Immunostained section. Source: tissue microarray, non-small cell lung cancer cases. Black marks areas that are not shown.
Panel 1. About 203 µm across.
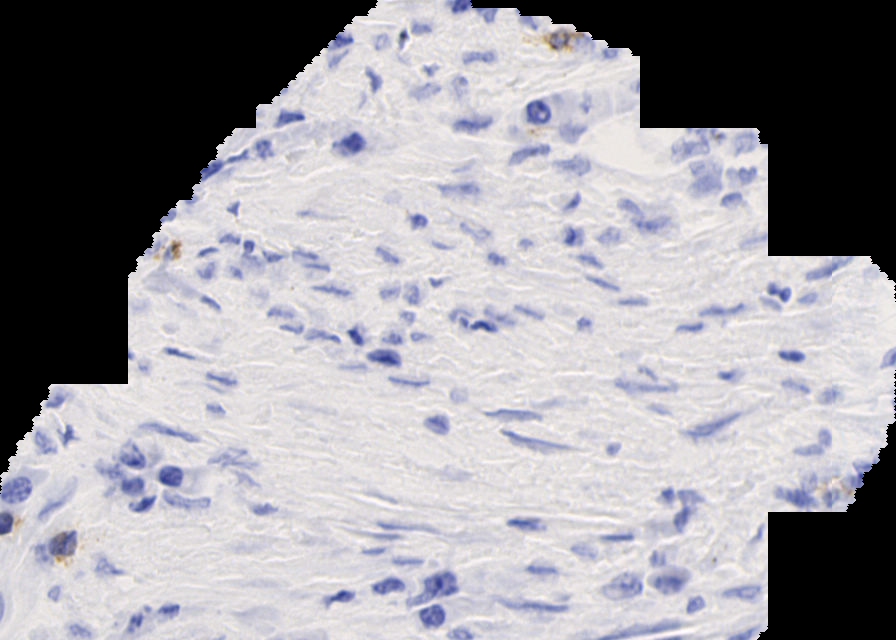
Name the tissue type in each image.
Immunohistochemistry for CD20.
Stroma.
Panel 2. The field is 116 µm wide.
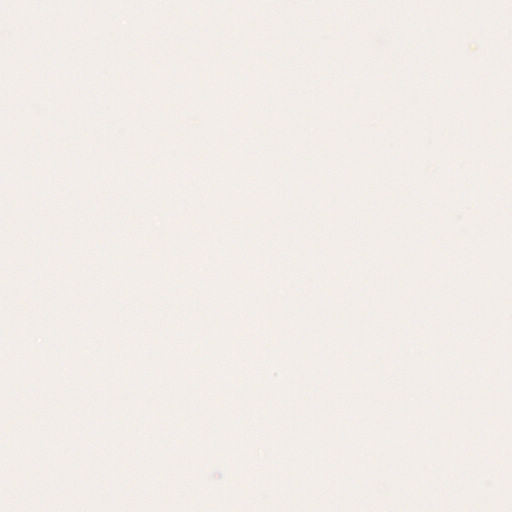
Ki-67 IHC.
Background.
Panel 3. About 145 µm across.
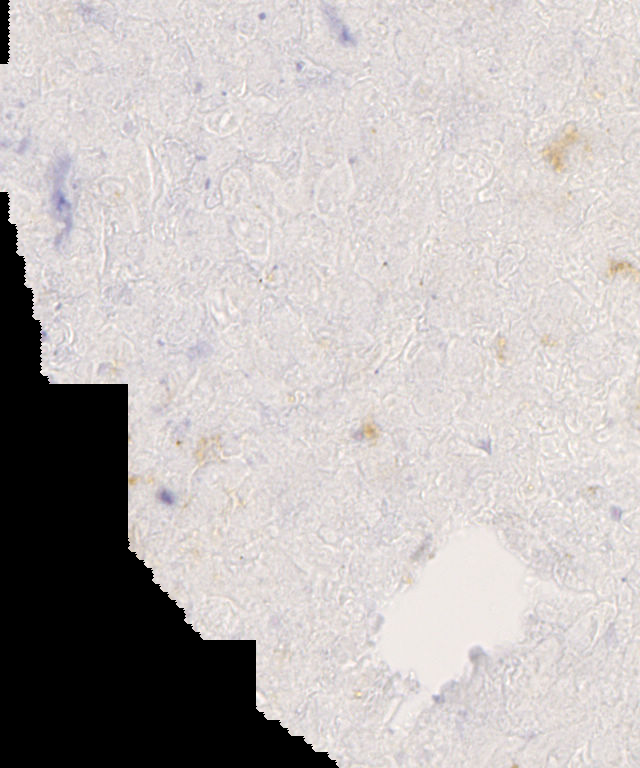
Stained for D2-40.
Necrotic tissue.